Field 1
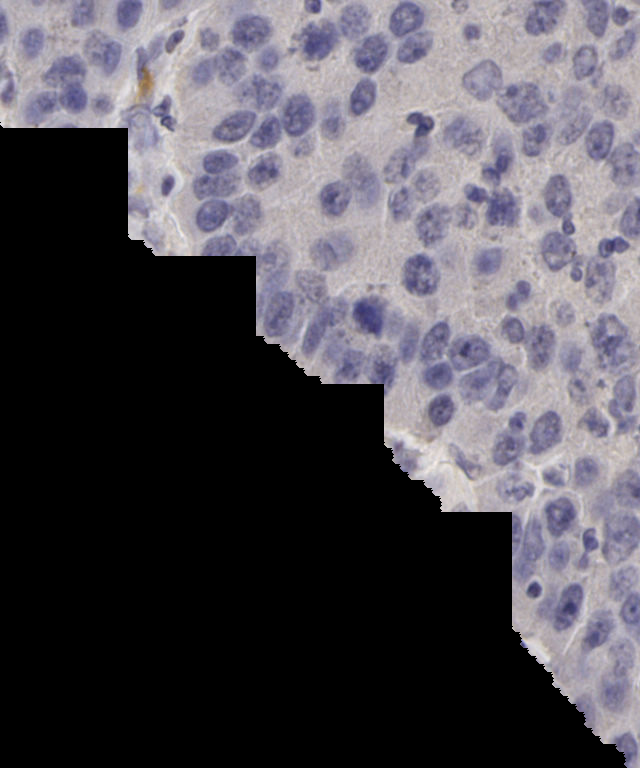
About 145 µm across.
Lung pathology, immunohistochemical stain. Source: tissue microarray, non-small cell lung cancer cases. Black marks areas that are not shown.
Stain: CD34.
Tumor cells.
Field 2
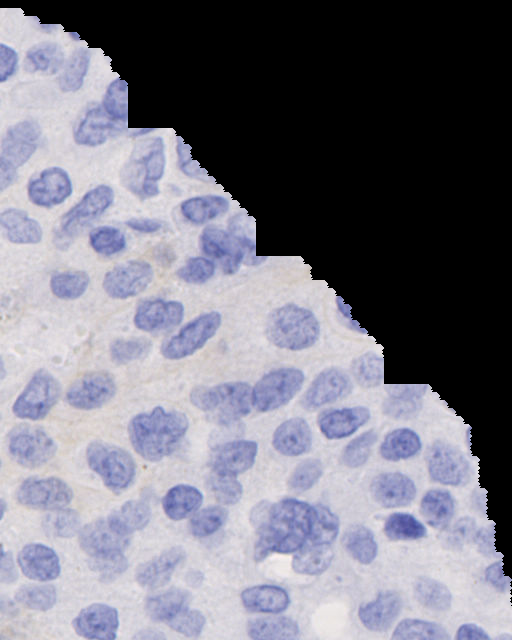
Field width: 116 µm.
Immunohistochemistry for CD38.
Predominantly tumor cells.